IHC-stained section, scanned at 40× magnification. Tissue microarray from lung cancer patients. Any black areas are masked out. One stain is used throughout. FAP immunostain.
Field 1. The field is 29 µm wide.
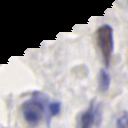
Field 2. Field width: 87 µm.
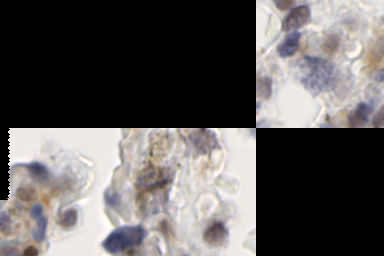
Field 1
Tissue type: alveolar tissue.
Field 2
The region was marked as alveolar tissue.